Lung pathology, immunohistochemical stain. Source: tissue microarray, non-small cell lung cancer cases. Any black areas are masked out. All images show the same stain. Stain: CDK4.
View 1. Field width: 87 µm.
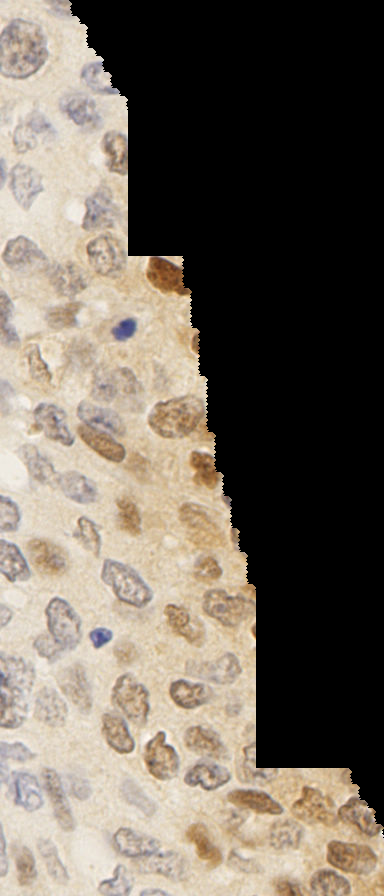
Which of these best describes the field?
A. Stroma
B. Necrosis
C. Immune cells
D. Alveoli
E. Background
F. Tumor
F. Tumor
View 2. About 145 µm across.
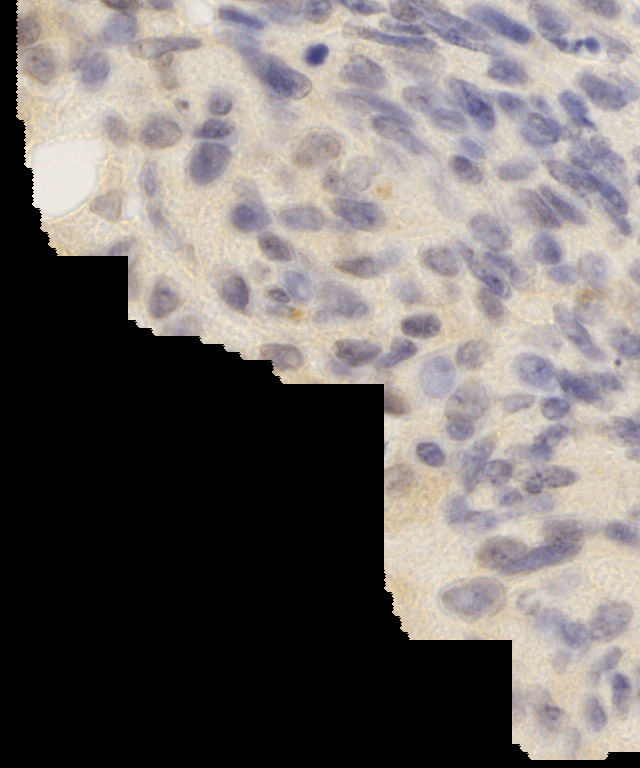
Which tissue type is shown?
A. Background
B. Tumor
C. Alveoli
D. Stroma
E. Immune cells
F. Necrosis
B. Tumor